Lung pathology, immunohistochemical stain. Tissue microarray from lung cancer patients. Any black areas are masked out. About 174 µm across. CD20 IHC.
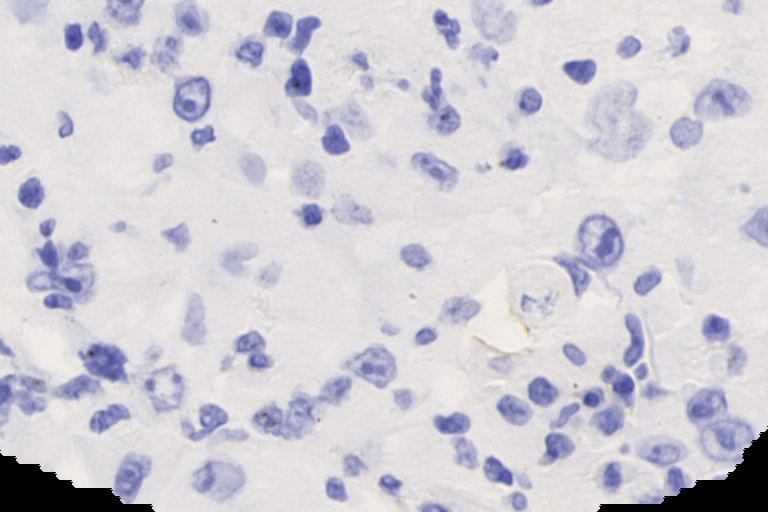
Tissue: tumor